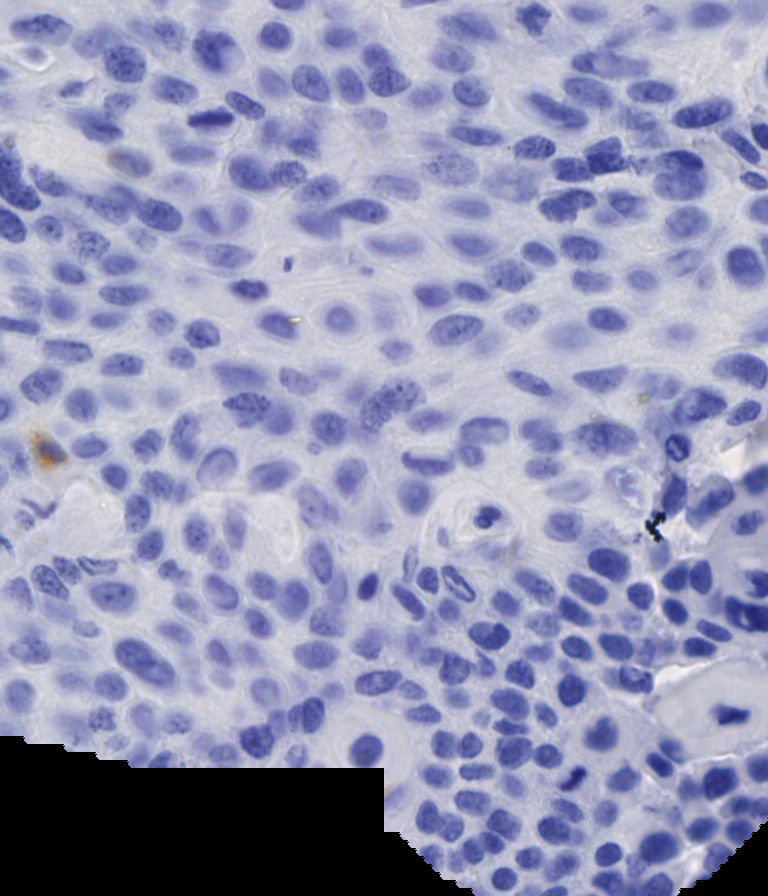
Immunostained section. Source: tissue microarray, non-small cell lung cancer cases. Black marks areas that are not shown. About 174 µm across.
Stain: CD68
Tissue: tumor